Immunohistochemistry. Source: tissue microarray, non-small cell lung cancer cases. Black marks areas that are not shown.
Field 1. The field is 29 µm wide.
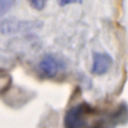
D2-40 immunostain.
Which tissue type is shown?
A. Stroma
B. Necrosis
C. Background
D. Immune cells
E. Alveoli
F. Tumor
E. Alveoli
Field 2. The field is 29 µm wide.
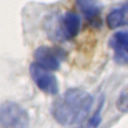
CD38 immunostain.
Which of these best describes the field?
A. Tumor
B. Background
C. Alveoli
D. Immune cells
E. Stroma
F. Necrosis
C. Alveoli